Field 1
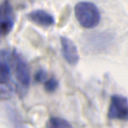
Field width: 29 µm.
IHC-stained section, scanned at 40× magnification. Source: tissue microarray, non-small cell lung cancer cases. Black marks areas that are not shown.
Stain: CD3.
The region was marked as alveolar tissue.
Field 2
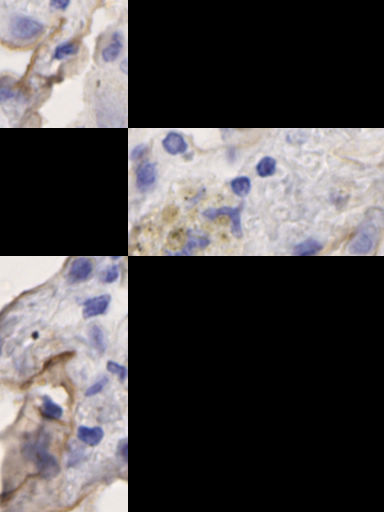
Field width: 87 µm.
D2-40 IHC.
This field shows alveolar tissue.